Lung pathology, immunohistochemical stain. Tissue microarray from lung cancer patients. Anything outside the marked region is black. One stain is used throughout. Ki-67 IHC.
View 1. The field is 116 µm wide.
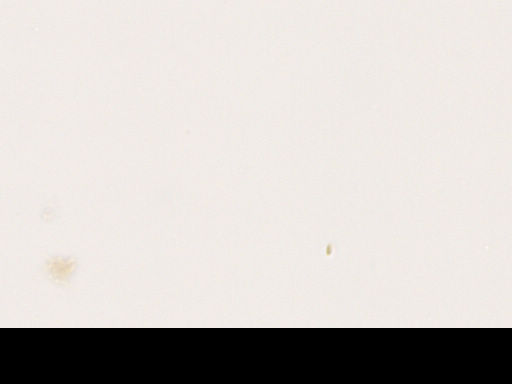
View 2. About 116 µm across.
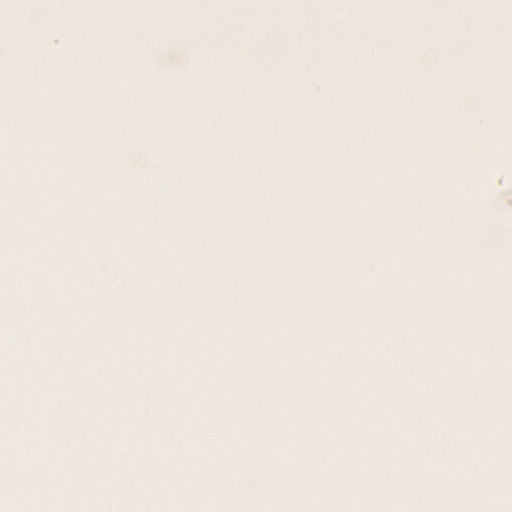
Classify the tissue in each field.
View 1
Background.
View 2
Background.